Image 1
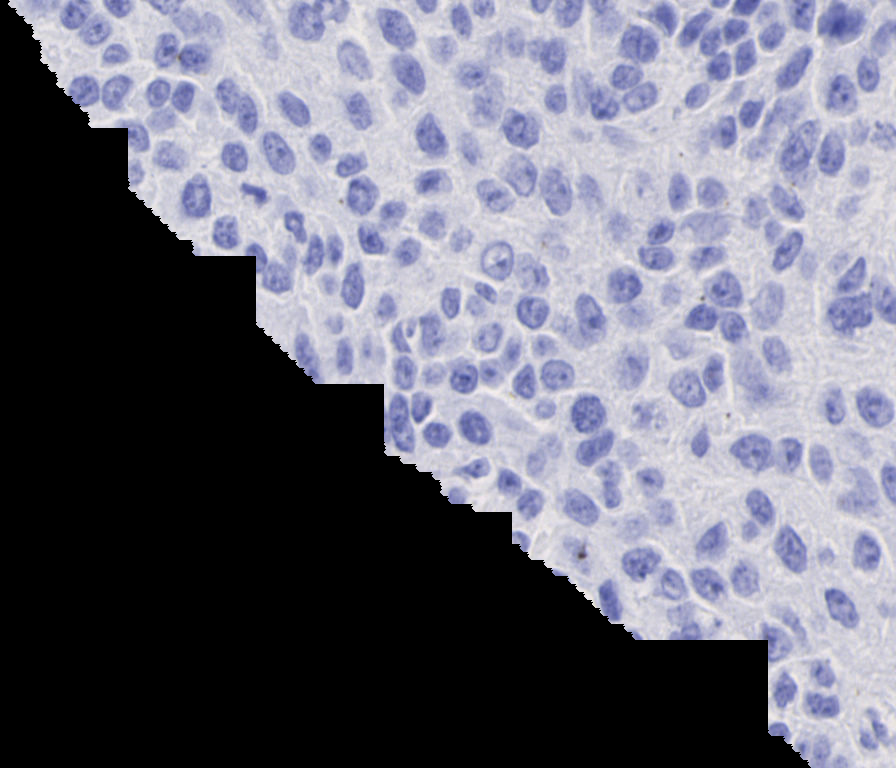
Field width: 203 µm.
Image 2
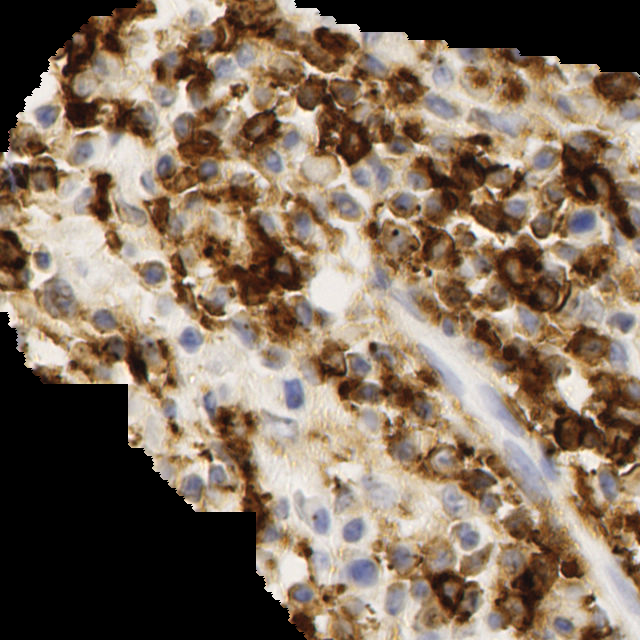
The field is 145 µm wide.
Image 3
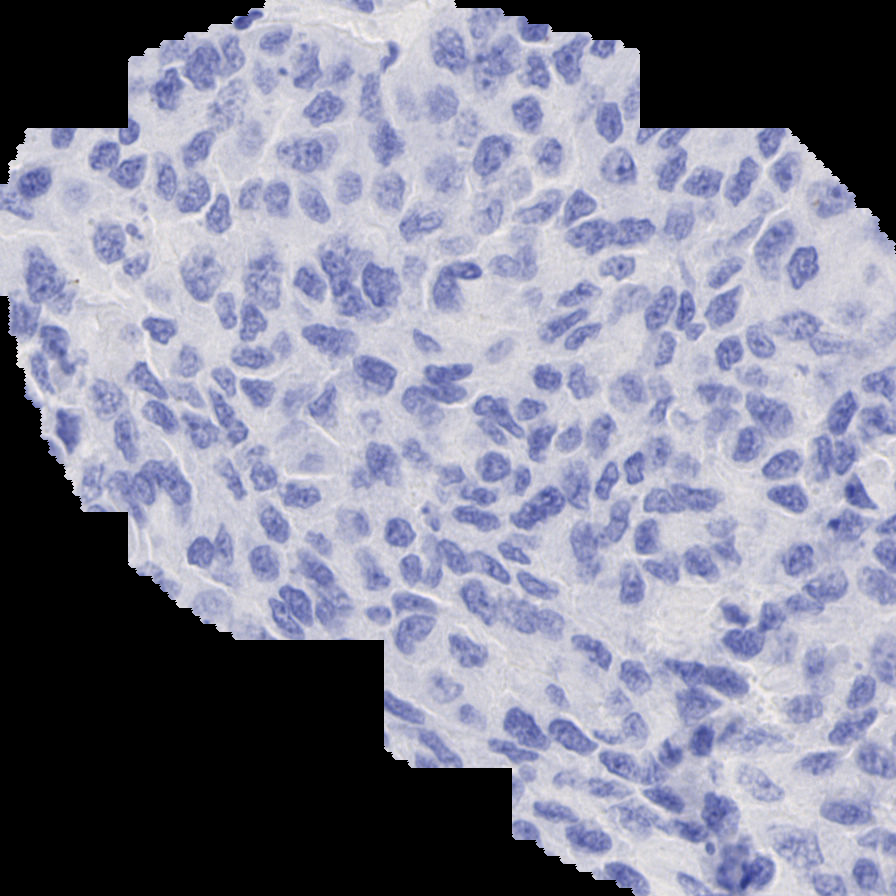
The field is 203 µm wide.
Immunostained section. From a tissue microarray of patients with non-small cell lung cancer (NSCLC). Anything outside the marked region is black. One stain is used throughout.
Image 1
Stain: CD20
Tissue: tumor
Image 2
Tissue: immune cells
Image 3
Tissue: tumor